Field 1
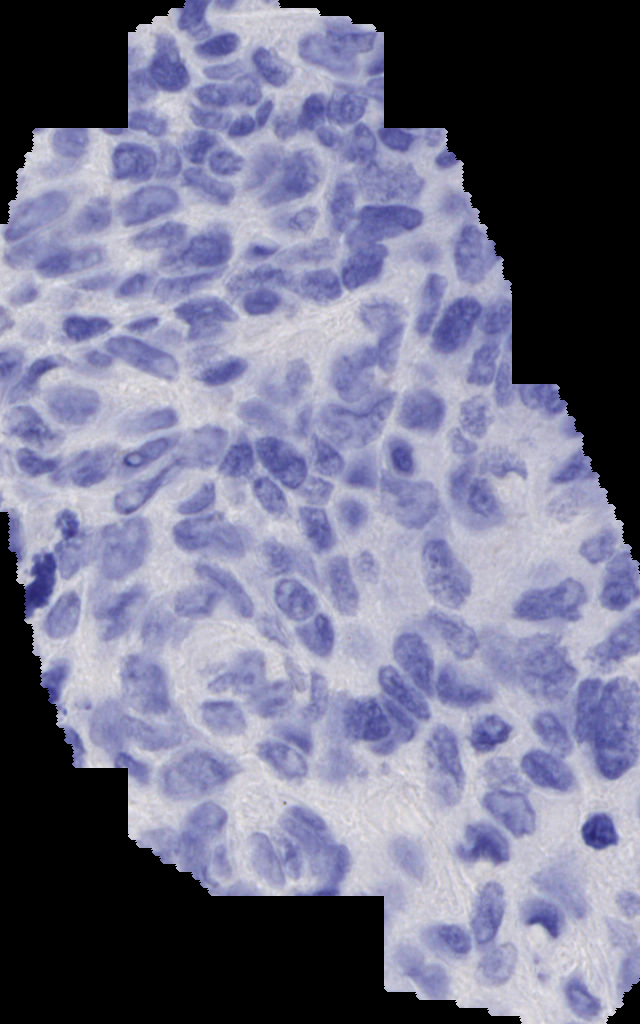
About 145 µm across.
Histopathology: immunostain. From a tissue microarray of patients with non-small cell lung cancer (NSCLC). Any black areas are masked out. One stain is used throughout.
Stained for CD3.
This field shows tumor tissue.
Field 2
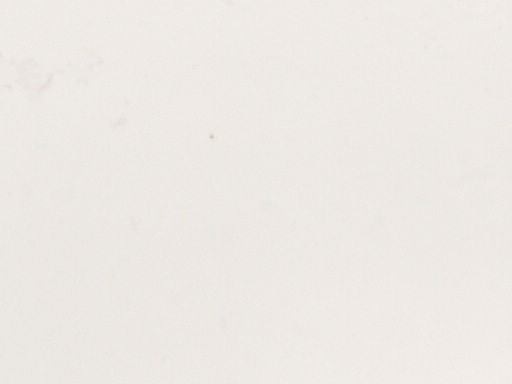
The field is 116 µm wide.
Background.
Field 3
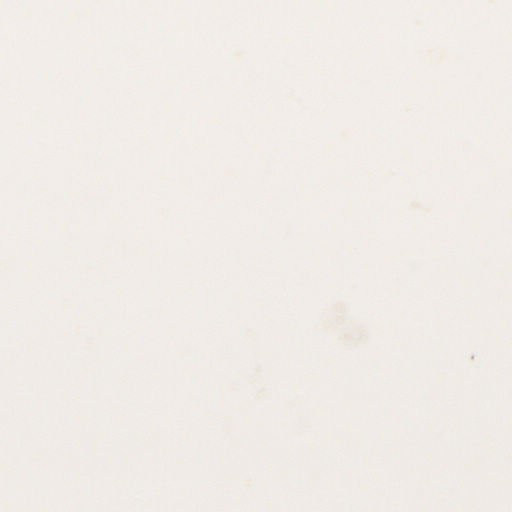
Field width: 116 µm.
Labeled "background".
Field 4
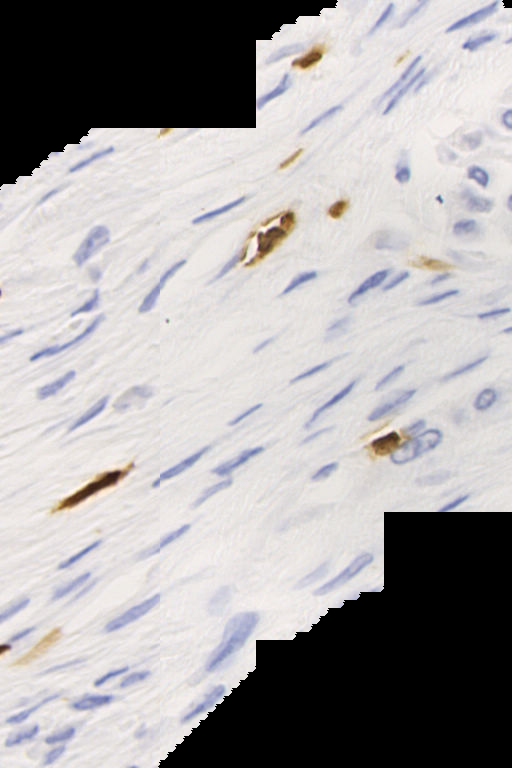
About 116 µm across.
Predominantly stroma.
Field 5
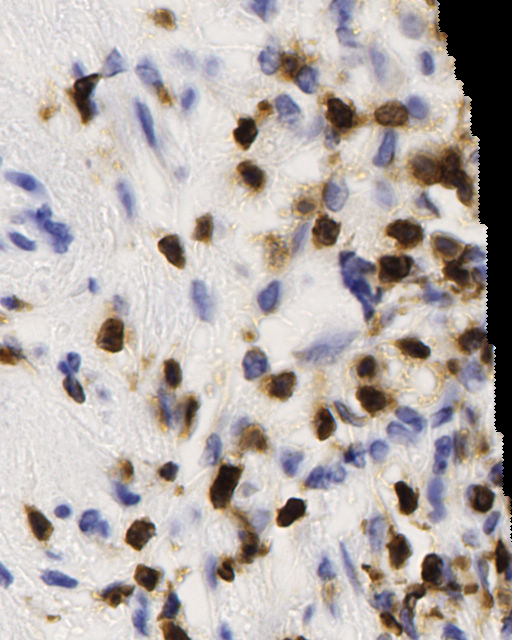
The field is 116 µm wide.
Tissue type: stroma.
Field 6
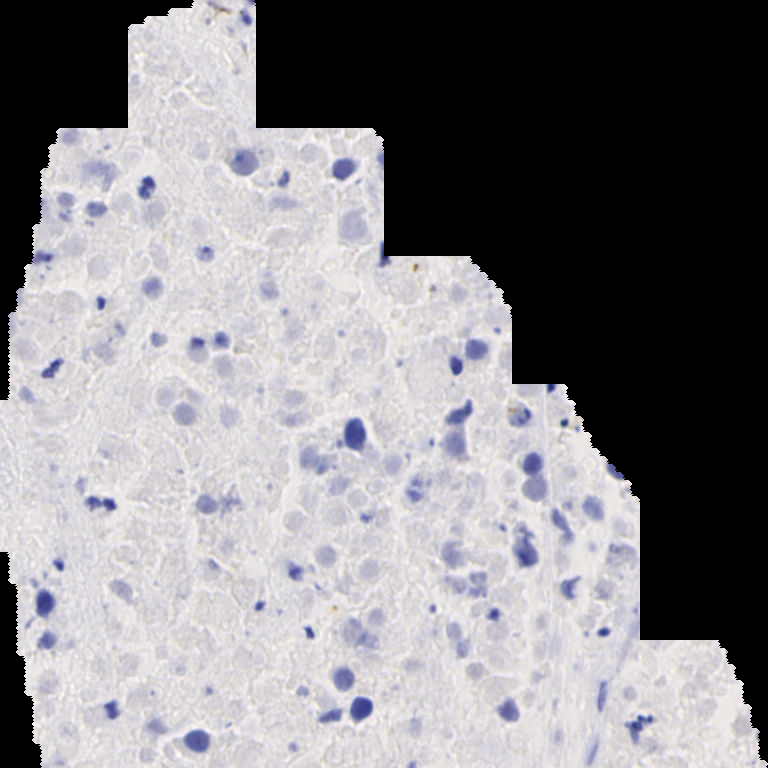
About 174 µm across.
The field consists mainly of necrotic tissue.